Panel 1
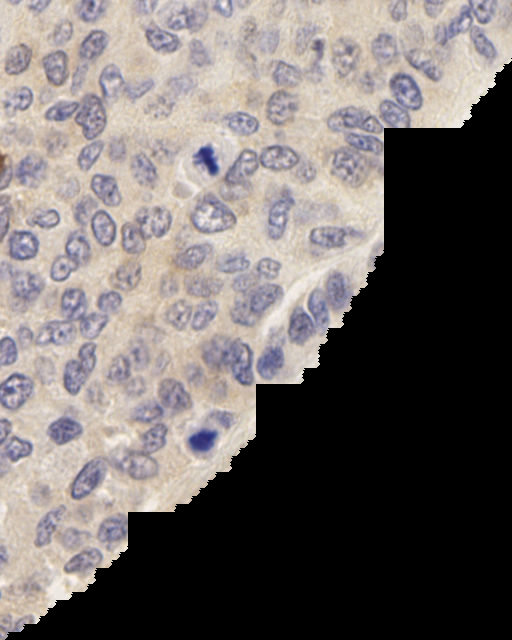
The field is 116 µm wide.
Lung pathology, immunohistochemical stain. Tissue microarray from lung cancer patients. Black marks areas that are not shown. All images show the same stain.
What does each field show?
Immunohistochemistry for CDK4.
Tumor.
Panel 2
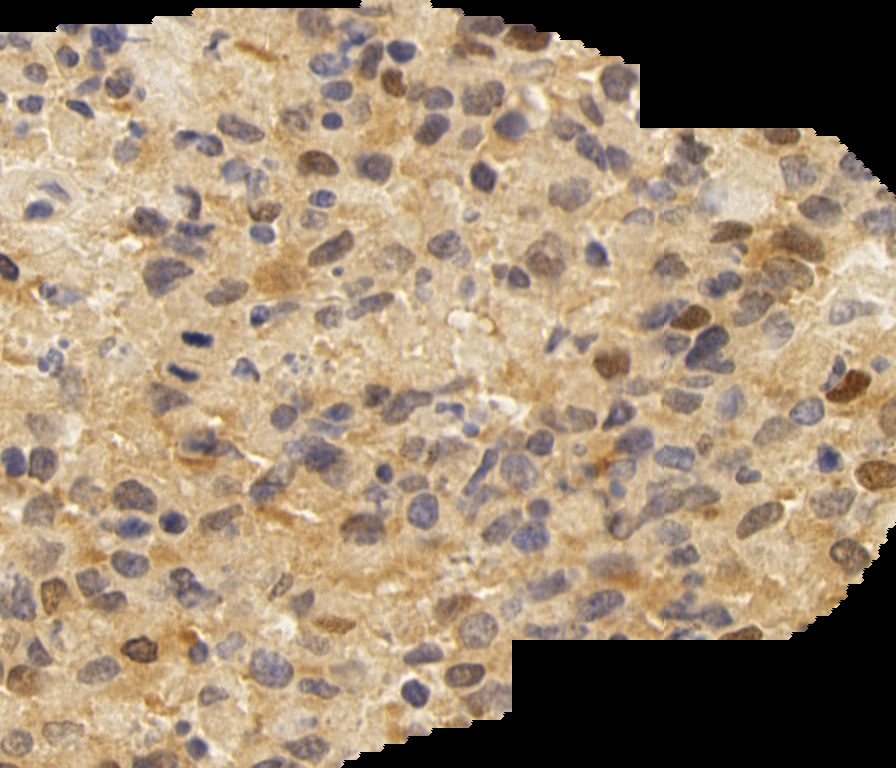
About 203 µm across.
Tumor.